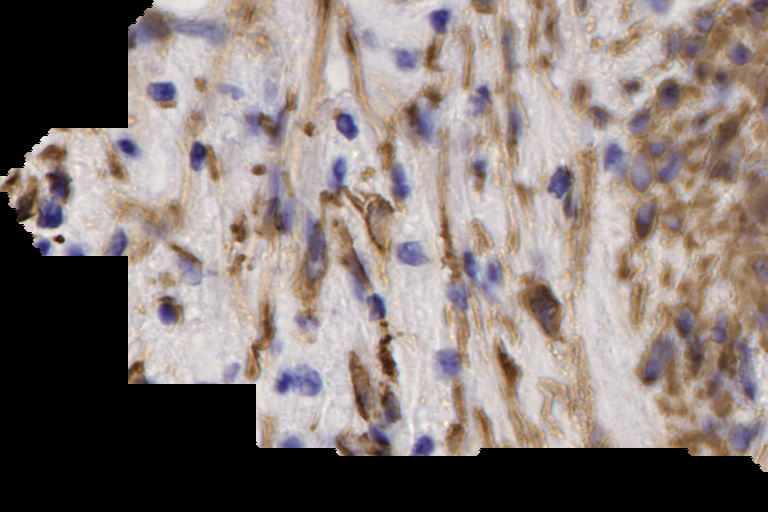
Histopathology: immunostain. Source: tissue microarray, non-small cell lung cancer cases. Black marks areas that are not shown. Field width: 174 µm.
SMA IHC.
Stromal tissue.